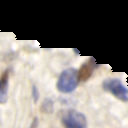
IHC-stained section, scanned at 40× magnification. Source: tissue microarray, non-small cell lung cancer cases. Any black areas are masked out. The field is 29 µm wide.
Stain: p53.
This field shows alveoli.